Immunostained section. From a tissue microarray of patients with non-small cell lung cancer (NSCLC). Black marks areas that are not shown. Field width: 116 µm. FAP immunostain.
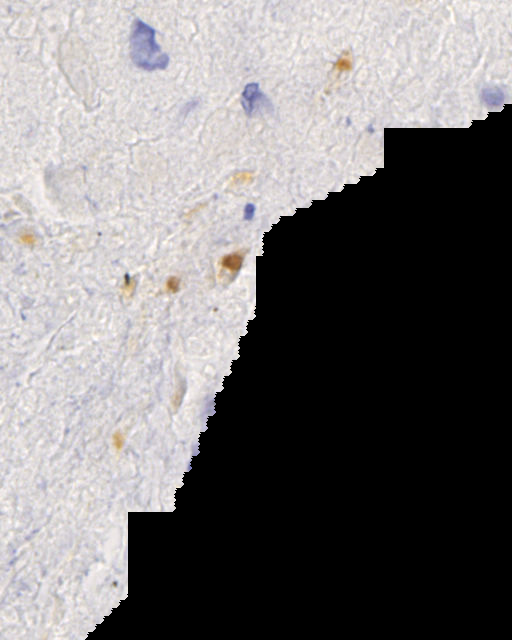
{"tissue": "necrosis"}